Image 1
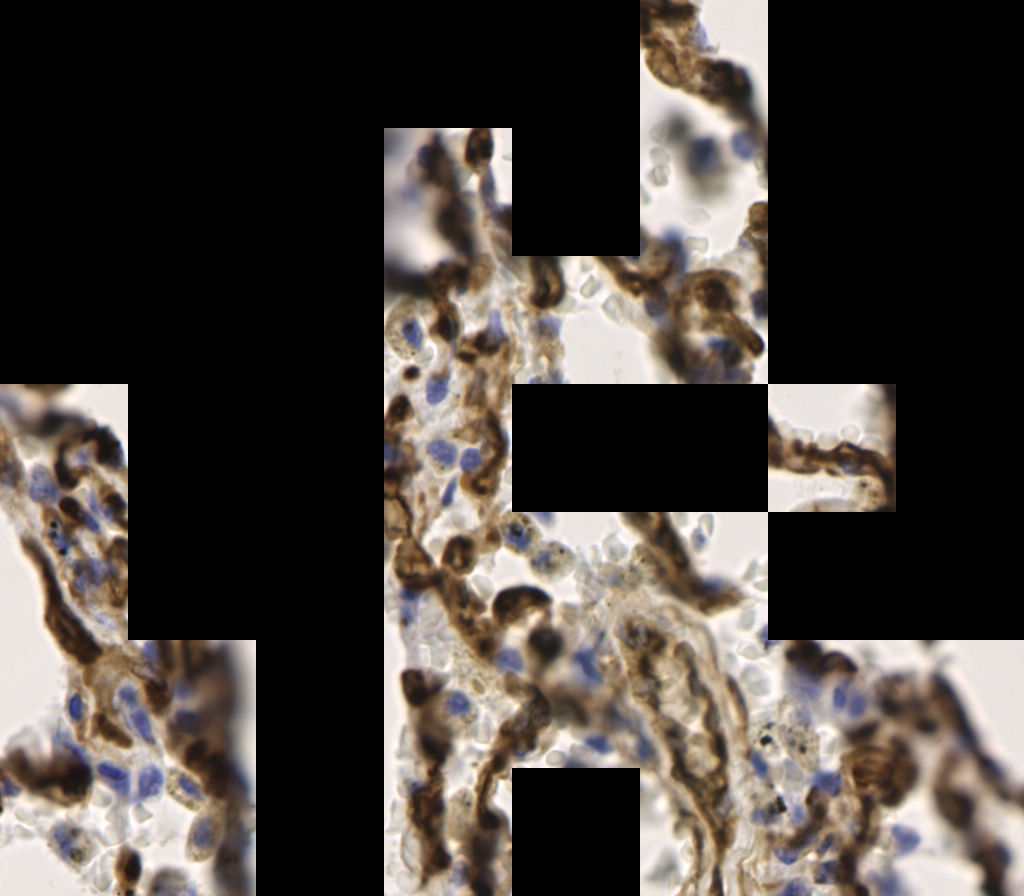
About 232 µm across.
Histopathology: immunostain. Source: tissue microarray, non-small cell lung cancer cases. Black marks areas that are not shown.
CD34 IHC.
Tissue type: alveolar tissue.
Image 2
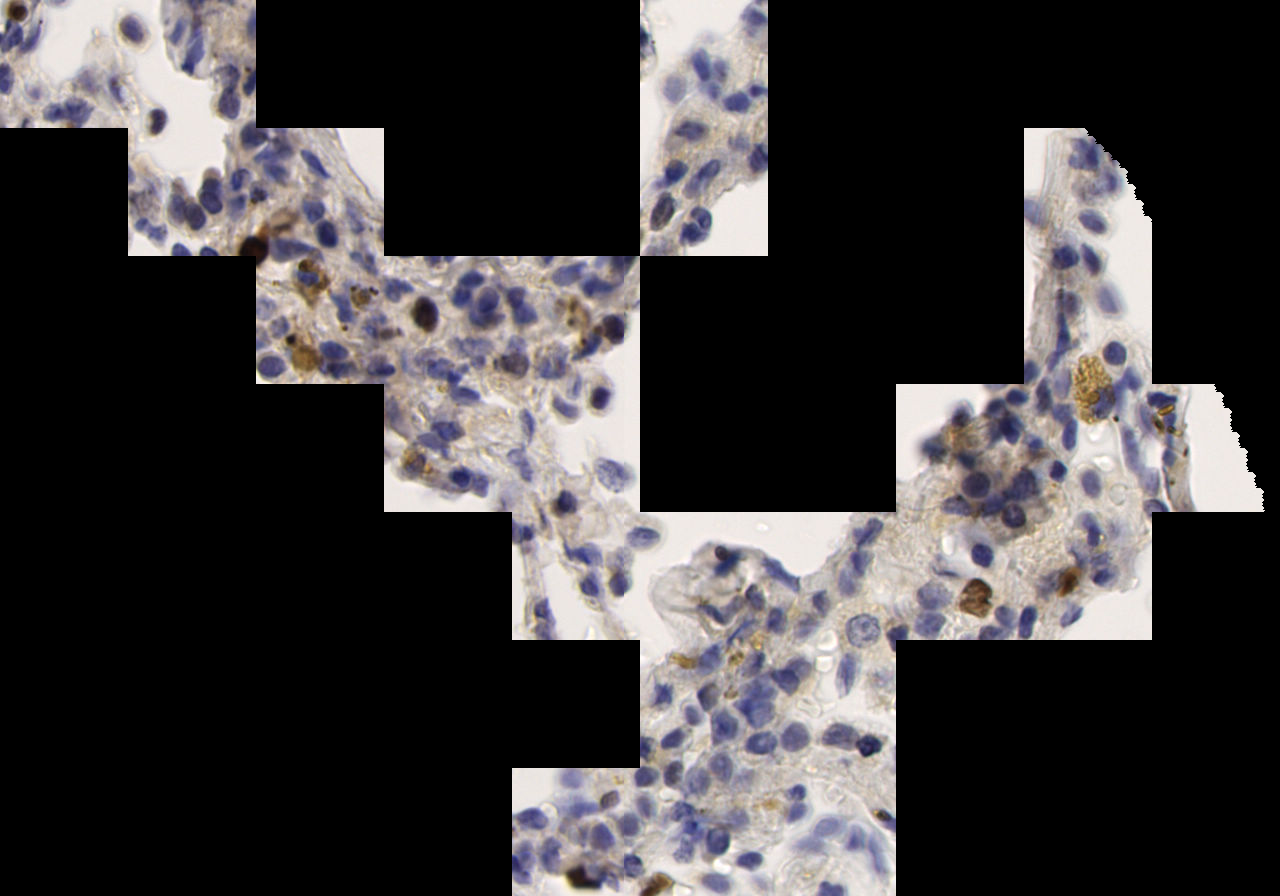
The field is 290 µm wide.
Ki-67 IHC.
Alveolar tissue.